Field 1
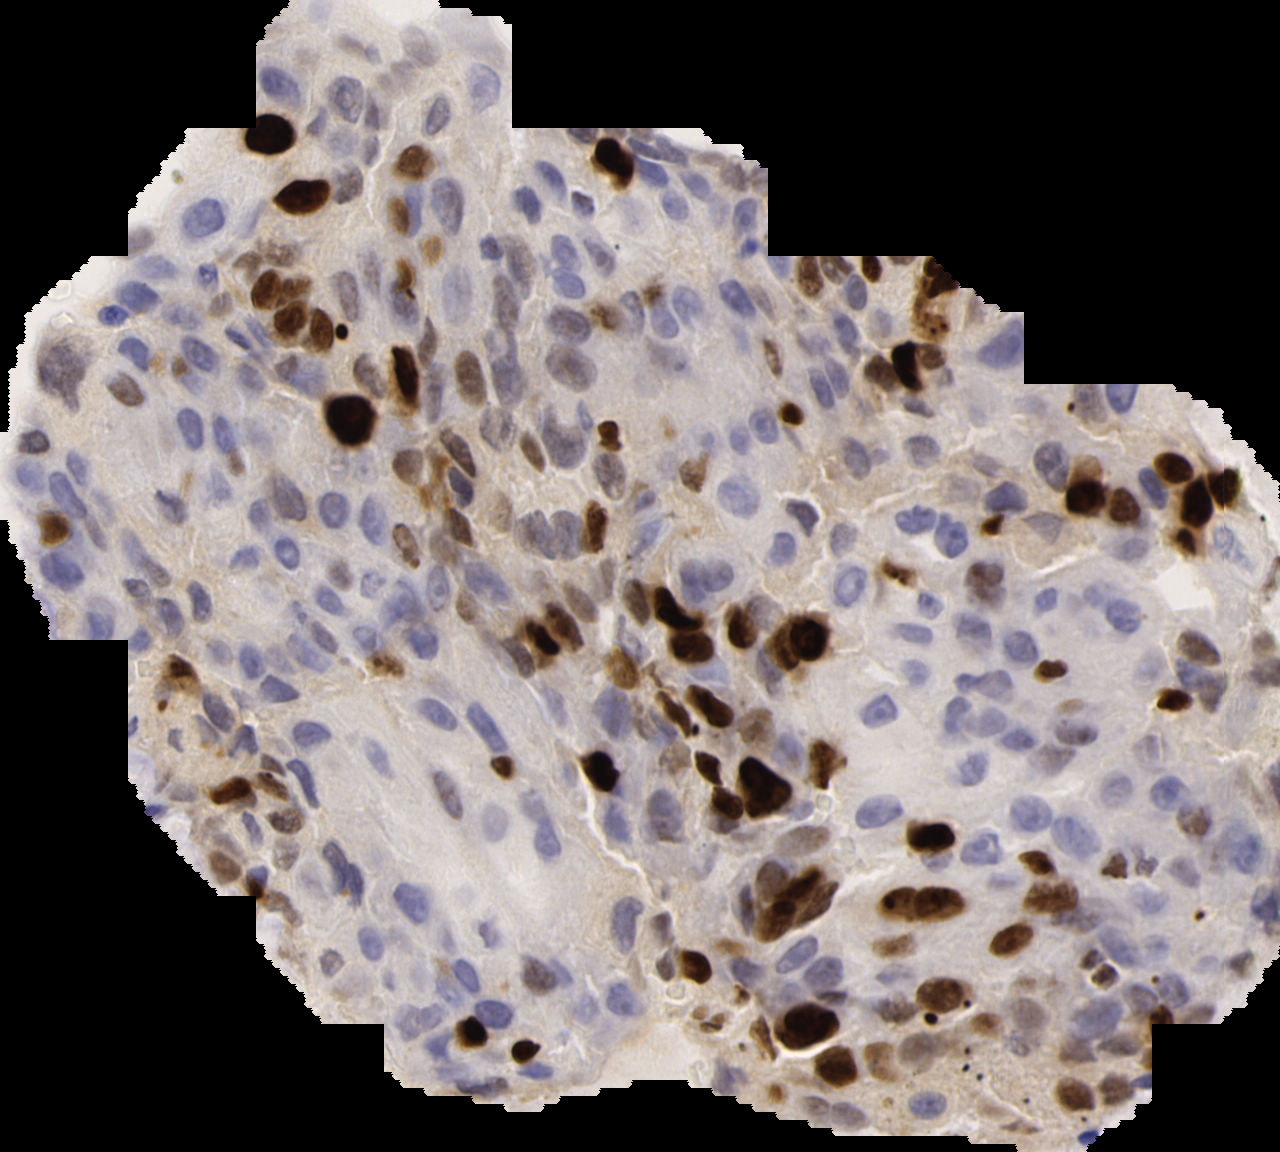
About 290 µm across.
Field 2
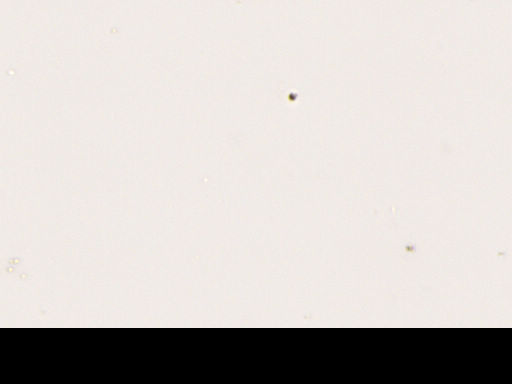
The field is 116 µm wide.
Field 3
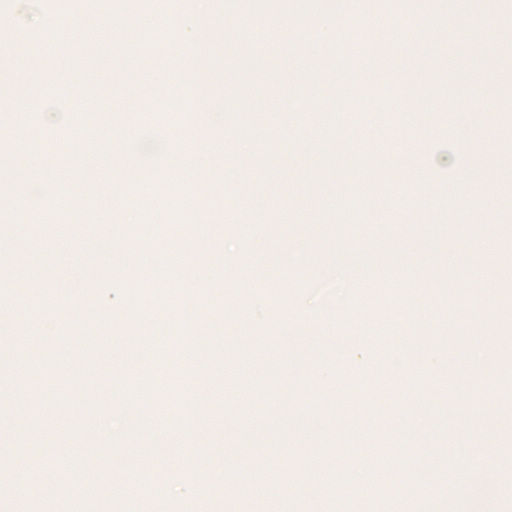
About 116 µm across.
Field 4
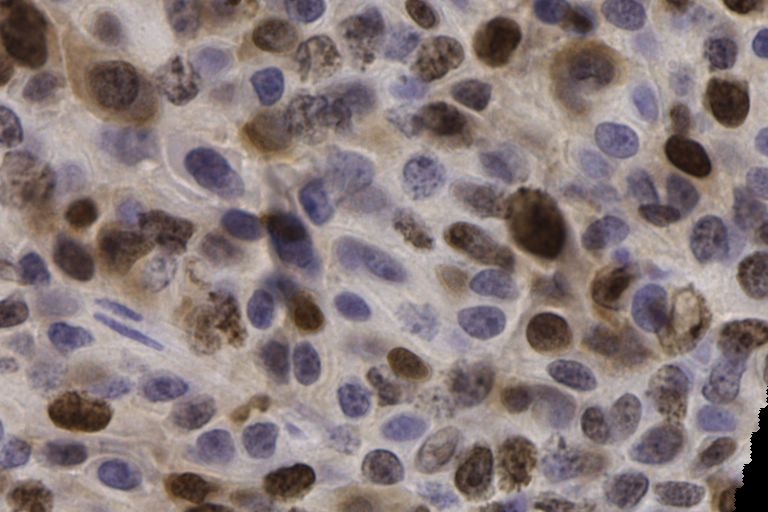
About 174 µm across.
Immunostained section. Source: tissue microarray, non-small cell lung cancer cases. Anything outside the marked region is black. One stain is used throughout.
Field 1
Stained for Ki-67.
The region was marked as tumor tissue.
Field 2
Tissue type: background.
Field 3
Tissue type: background.
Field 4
Tumor tissue.